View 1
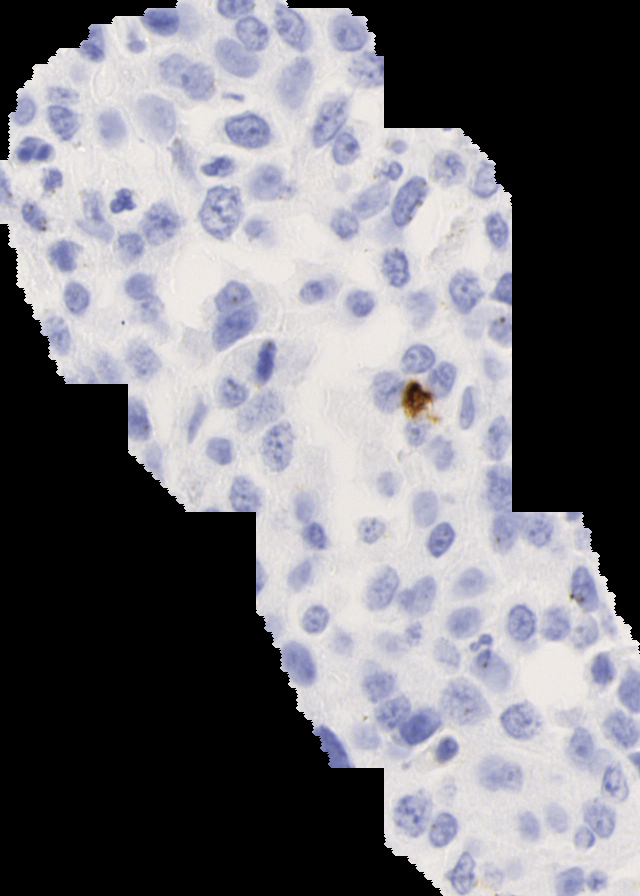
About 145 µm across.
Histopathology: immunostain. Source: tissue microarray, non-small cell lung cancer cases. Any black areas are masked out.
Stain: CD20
Tissue: tumor
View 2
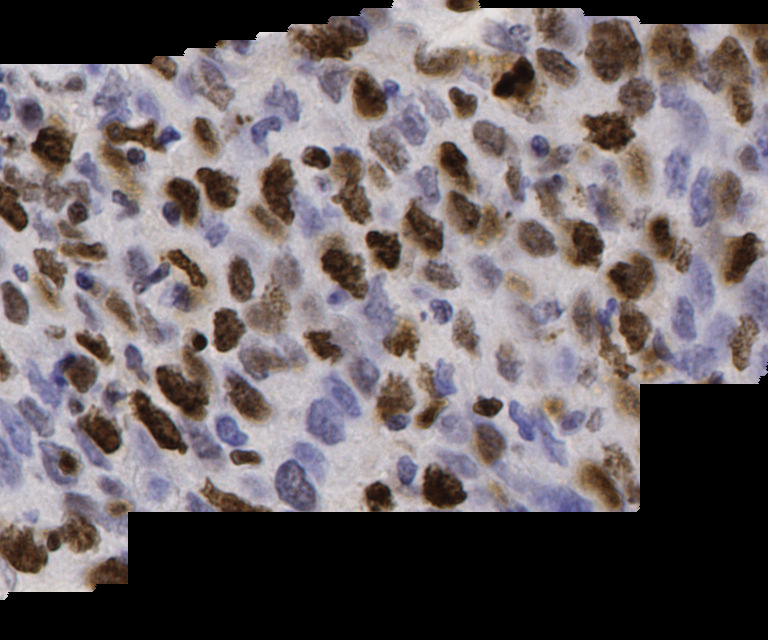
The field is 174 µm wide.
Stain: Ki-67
Tissue: tumor
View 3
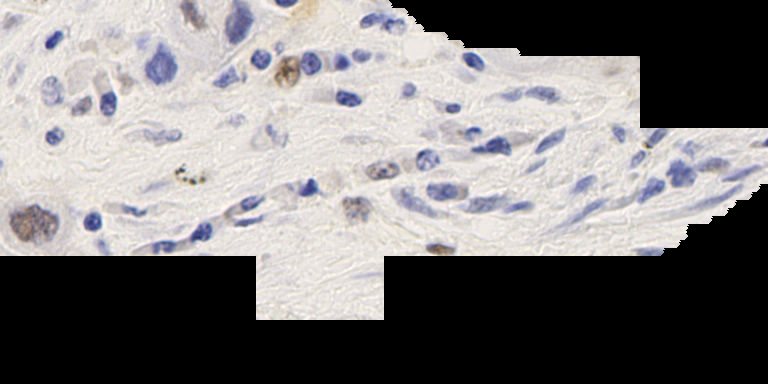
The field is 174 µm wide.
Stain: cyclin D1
Tissue: stroma